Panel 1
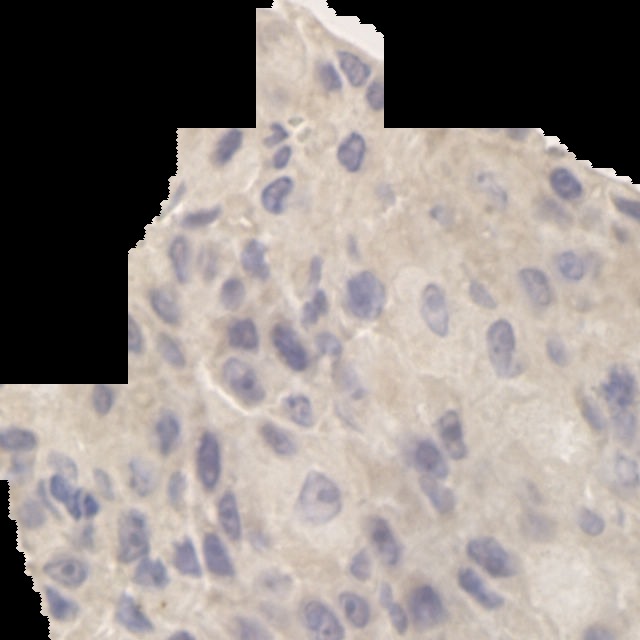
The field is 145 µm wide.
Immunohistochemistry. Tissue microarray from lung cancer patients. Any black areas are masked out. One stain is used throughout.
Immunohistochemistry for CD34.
Tumor tissue.
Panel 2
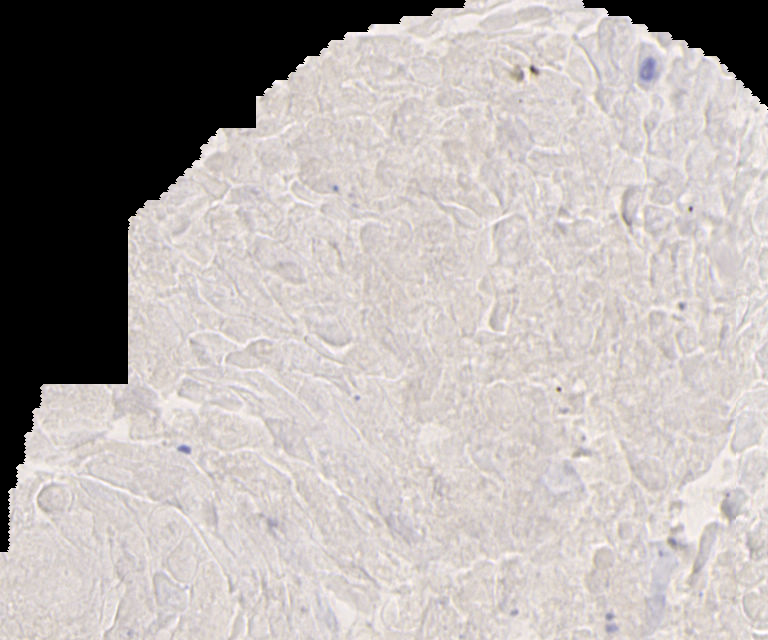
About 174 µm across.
Necrotic tissue.
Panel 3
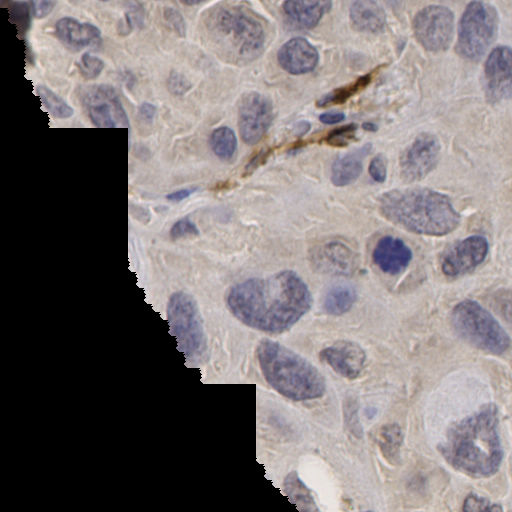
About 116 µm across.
Tumor tissue.